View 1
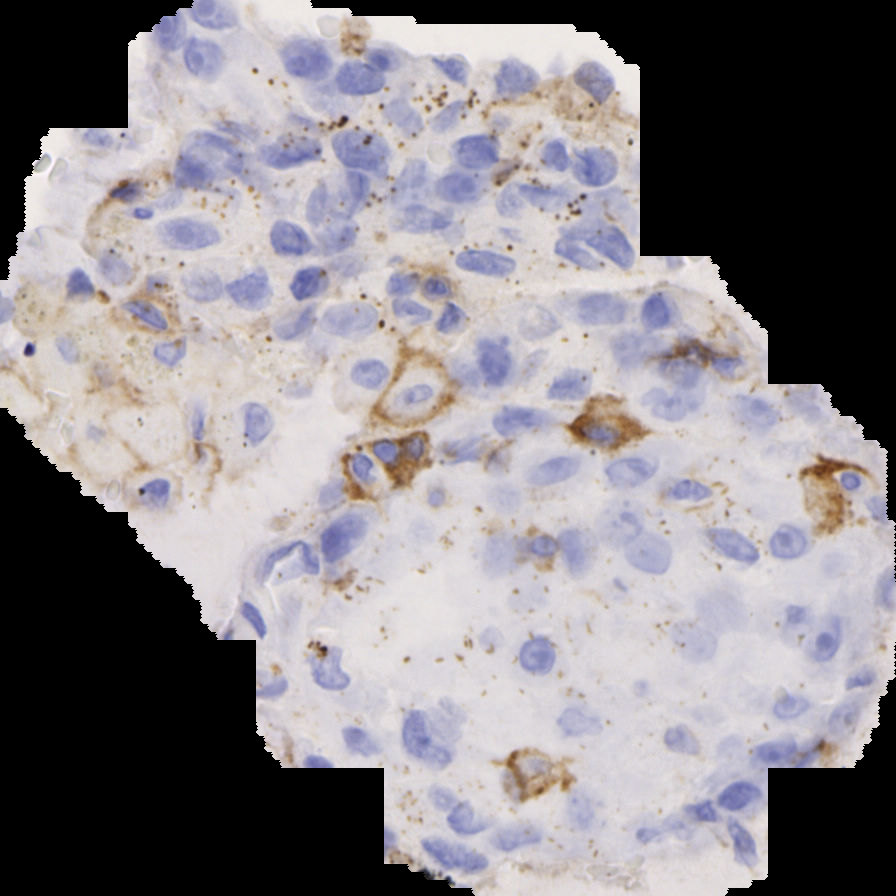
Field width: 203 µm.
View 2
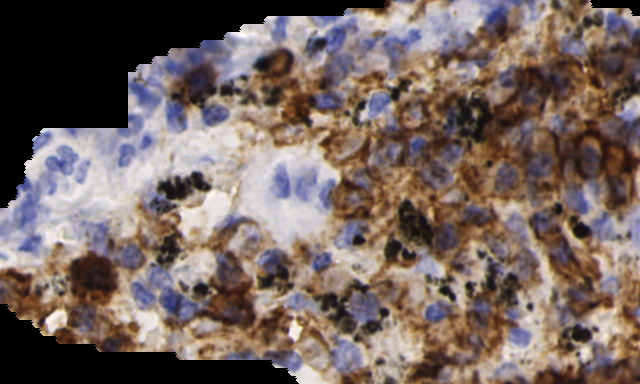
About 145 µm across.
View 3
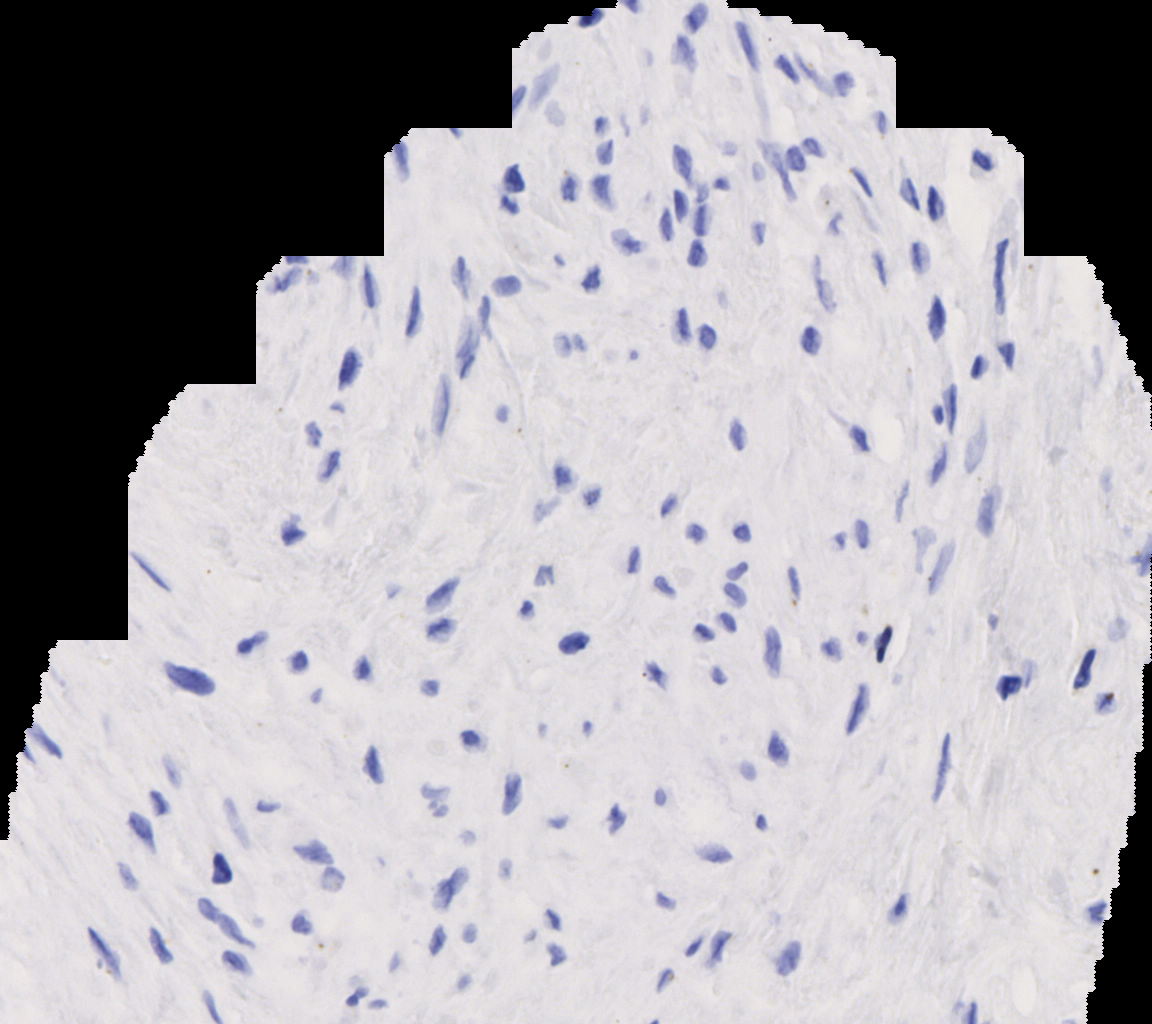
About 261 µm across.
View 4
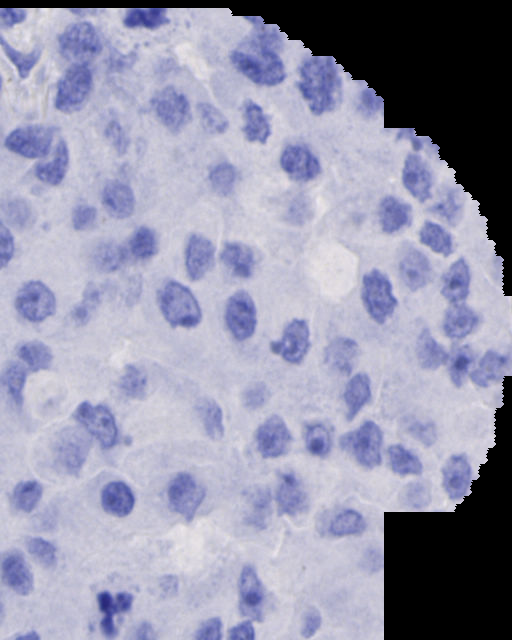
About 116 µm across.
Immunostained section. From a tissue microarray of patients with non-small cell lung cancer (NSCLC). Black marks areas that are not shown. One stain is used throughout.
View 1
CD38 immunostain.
This field shows tumor.
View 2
This field shows immune cells.
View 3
The field consists mainly of stroma.
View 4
Tissue type: tumor.